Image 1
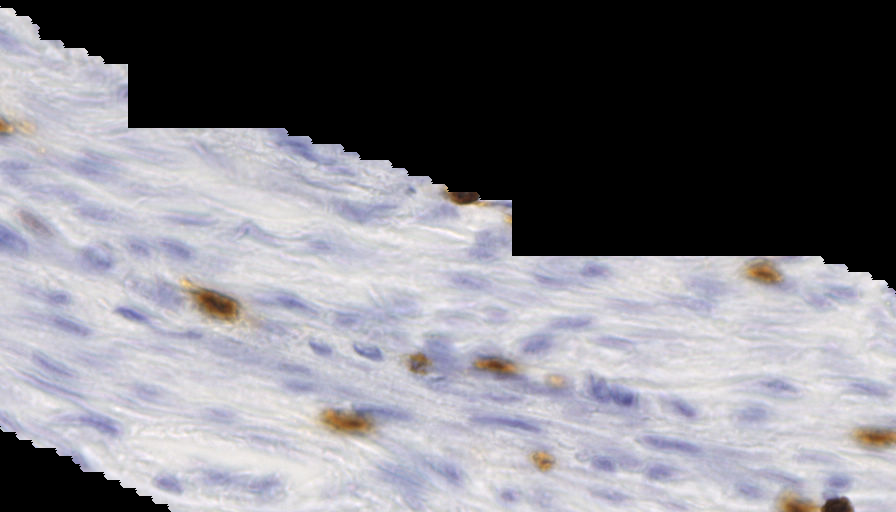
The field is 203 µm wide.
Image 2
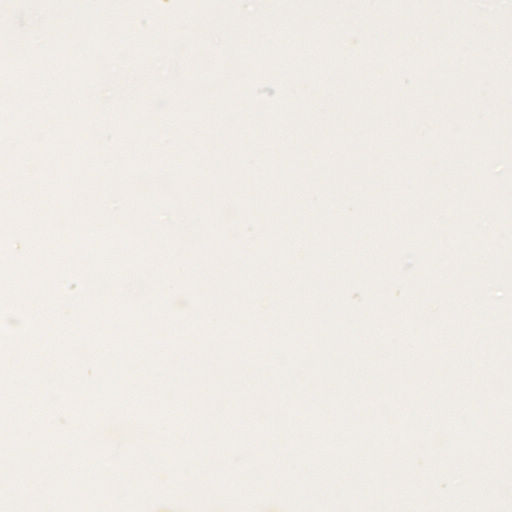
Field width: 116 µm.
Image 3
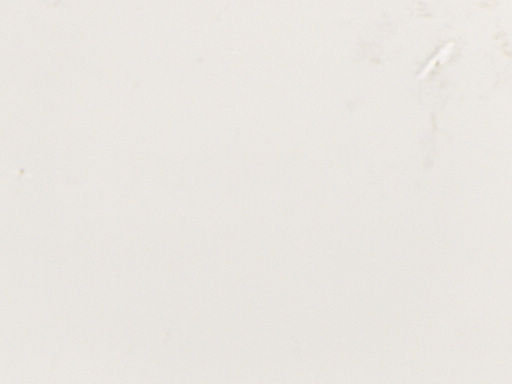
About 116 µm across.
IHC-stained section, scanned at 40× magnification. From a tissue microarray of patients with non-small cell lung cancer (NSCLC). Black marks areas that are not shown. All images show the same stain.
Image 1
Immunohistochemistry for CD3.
The field consists mainly of stromal tissue.
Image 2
Background.
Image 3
Tissue type: background.